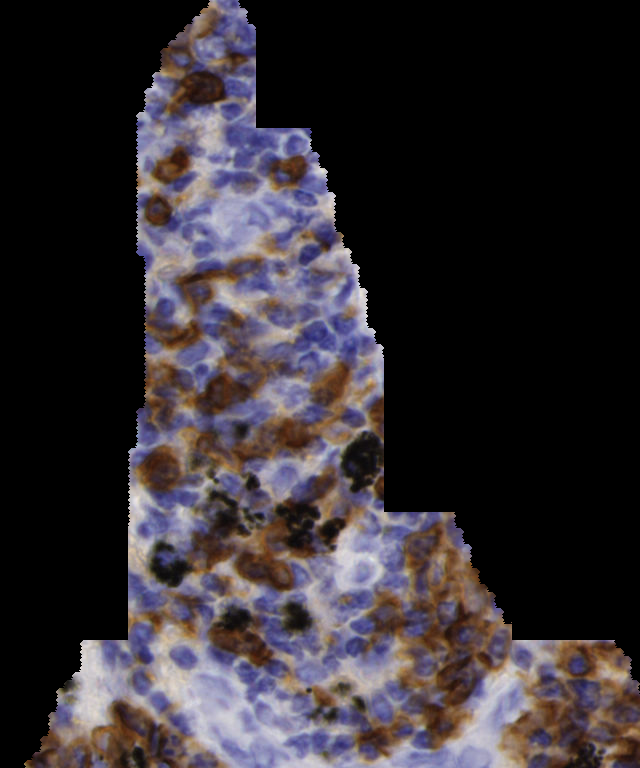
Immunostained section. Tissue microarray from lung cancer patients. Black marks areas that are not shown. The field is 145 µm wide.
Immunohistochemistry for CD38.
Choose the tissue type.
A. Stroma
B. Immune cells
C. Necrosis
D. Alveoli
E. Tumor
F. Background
B. Immune cells